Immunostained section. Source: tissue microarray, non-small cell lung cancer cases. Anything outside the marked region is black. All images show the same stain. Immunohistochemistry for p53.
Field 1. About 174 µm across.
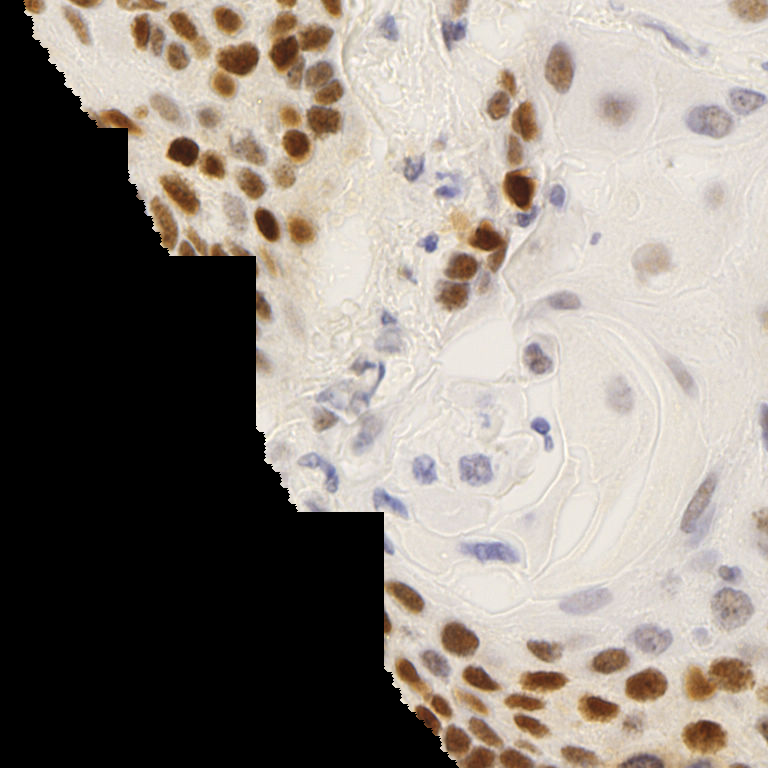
Tissue: tumor
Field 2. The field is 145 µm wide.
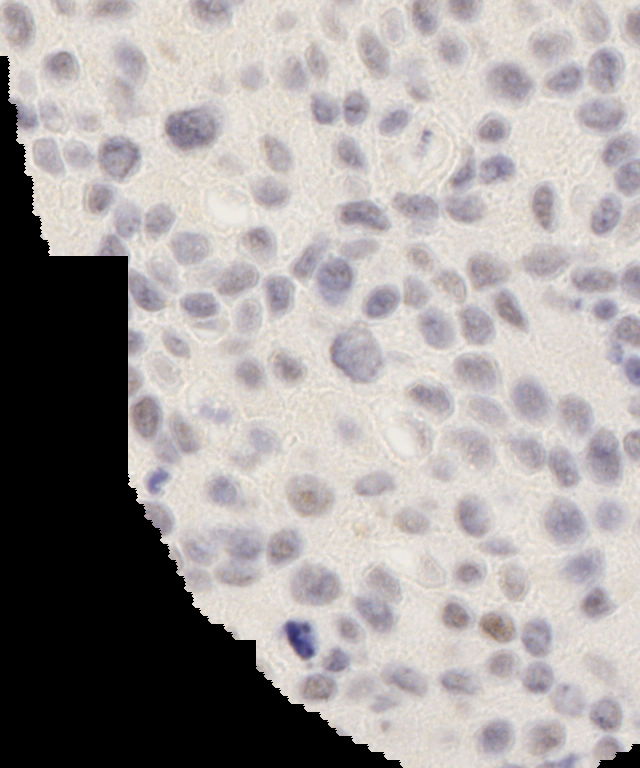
Tissue: tumor